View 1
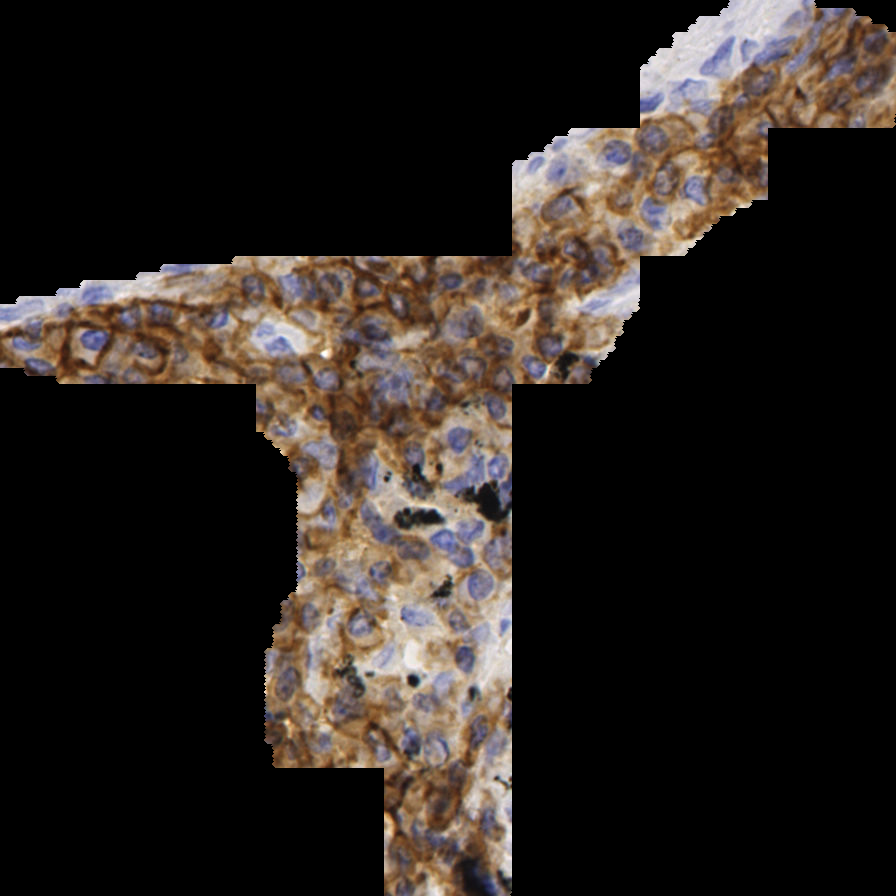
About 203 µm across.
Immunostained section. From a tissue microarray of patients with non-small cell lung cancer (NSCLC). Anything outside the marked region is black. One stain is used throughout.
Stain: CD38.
Predominantly immune cells.
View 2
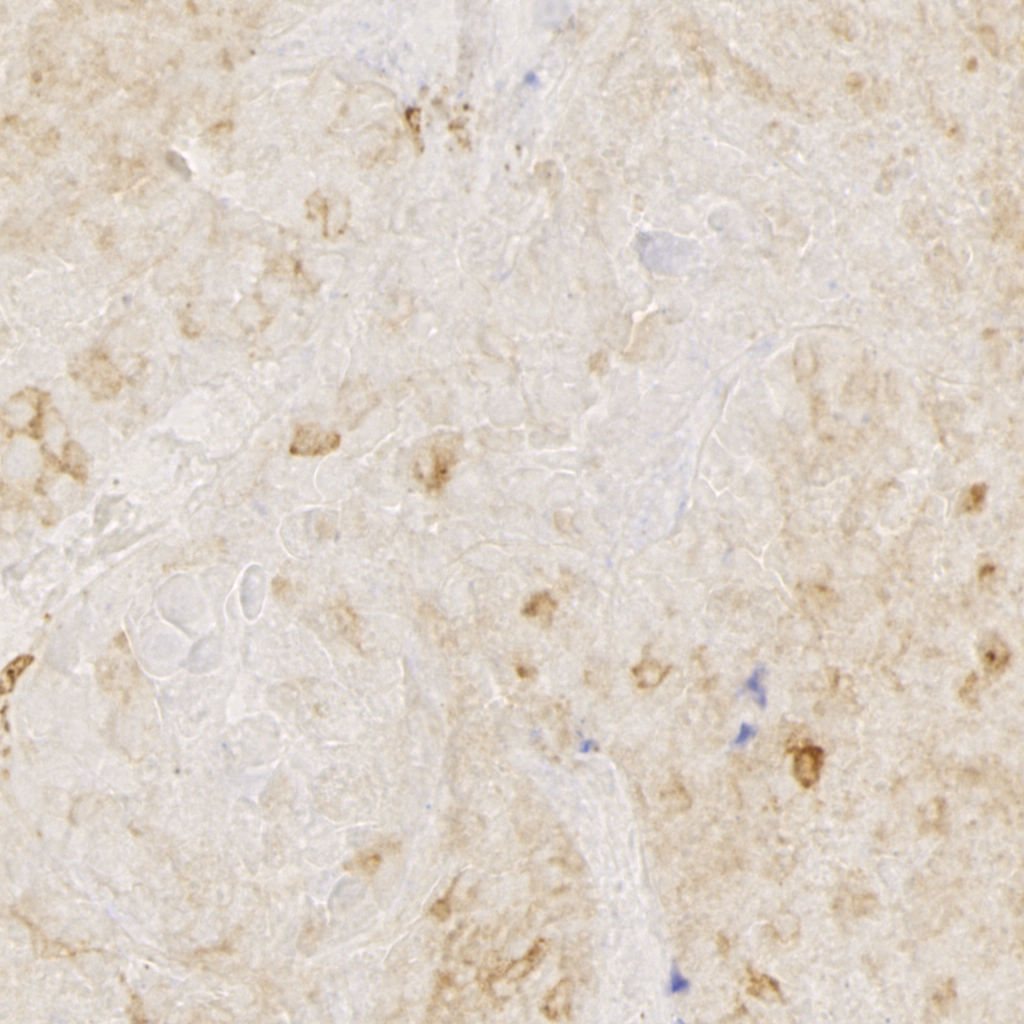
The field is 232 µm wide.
The field consists mainly of necrosis.